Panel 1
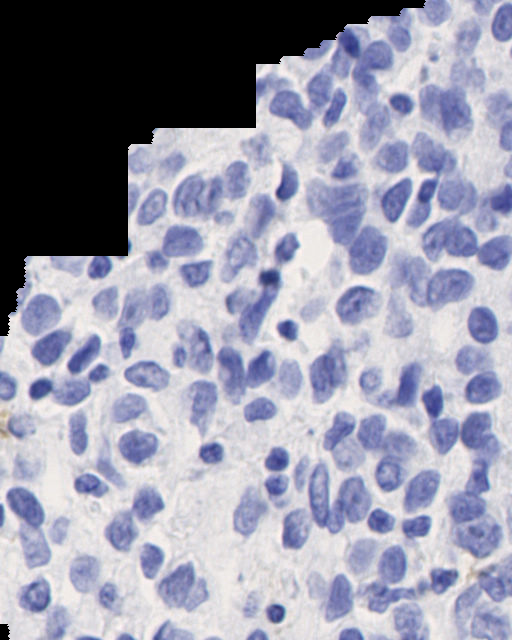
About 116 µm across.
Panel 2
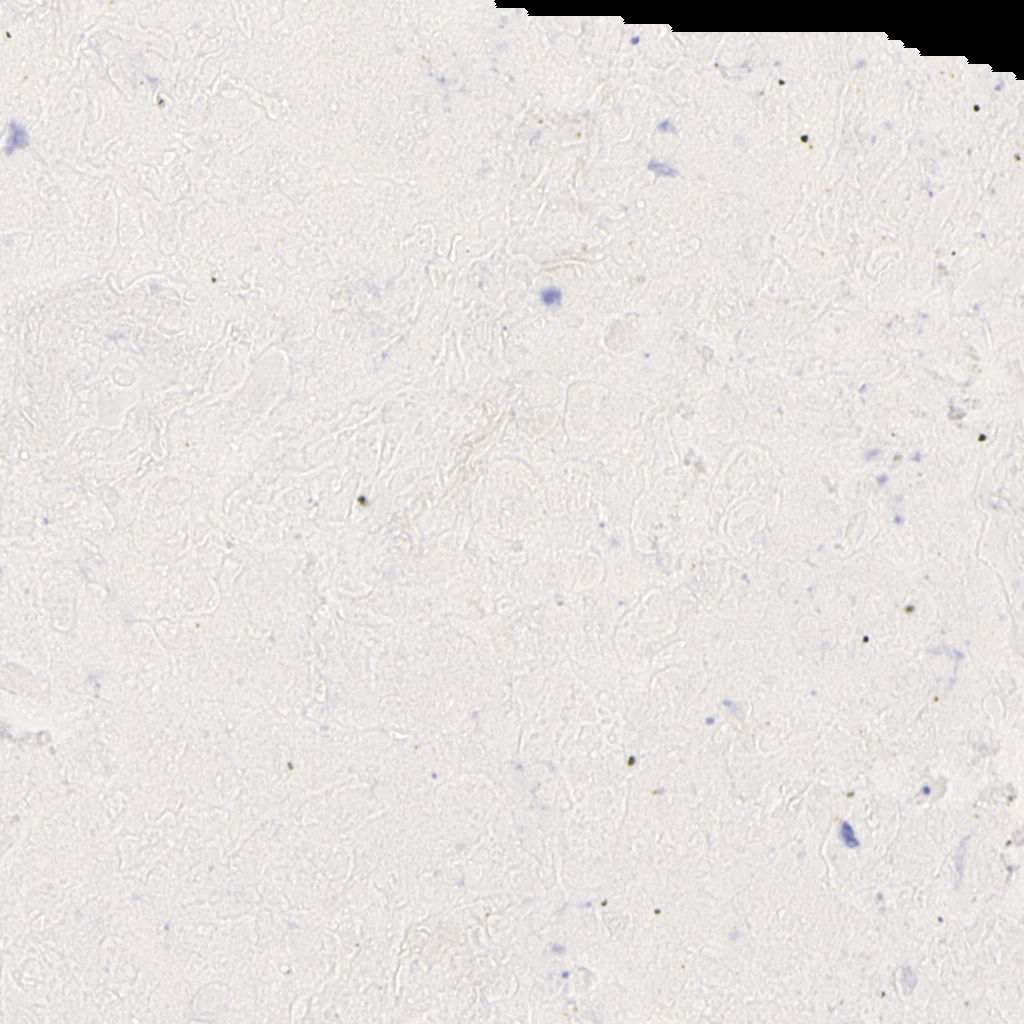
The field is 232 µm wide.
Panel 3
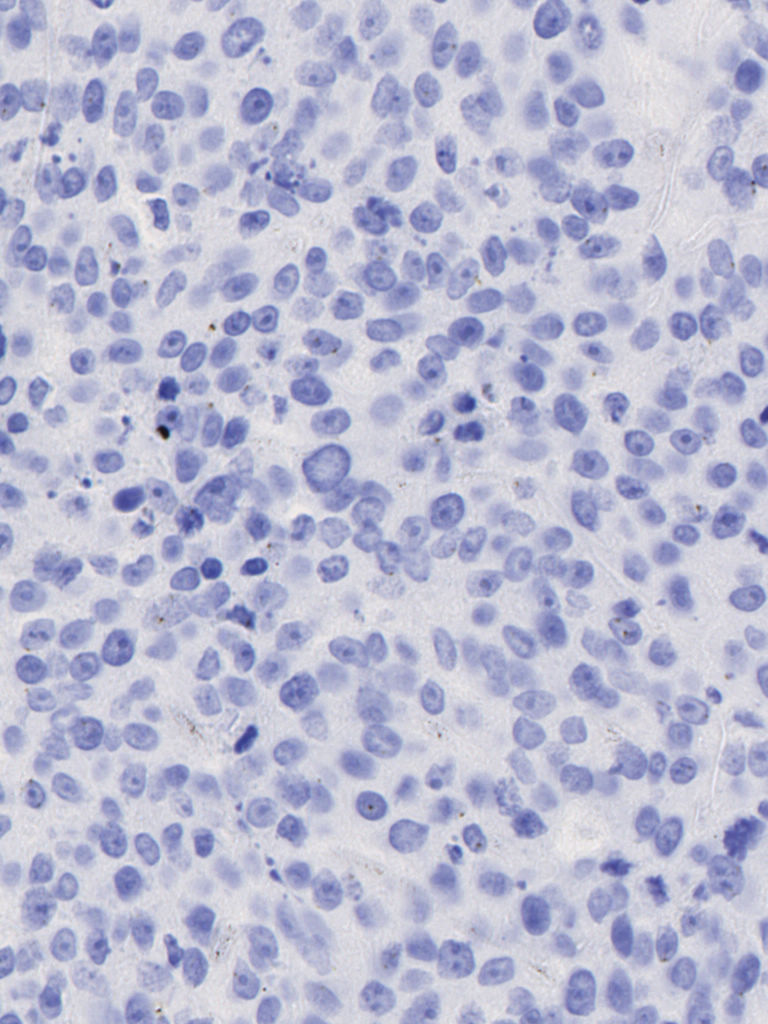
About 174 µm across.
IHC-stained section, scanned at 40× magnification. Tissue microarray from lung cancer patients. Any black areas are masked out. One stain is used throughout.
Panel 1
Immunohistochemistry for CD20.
Tissue type: tumor tissue.
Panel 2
Tissue type: necrotic tissue.
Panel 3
Tissue type: tumor tissue.